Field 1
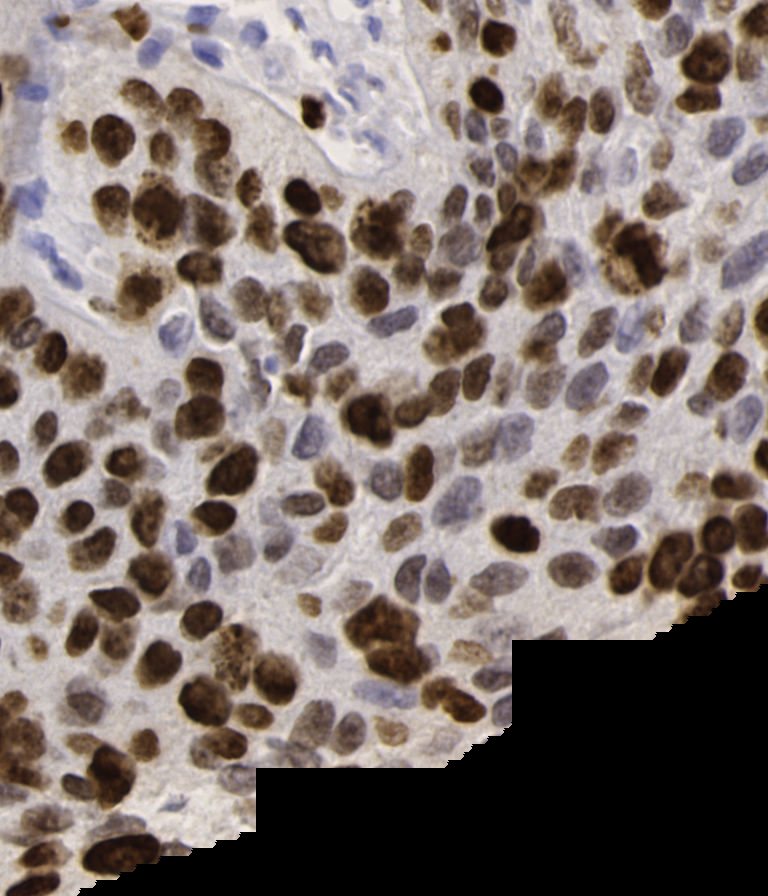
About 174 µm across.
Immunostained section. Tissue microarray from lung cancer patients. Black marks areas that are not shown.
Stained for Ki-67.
The region was marked as tumor.
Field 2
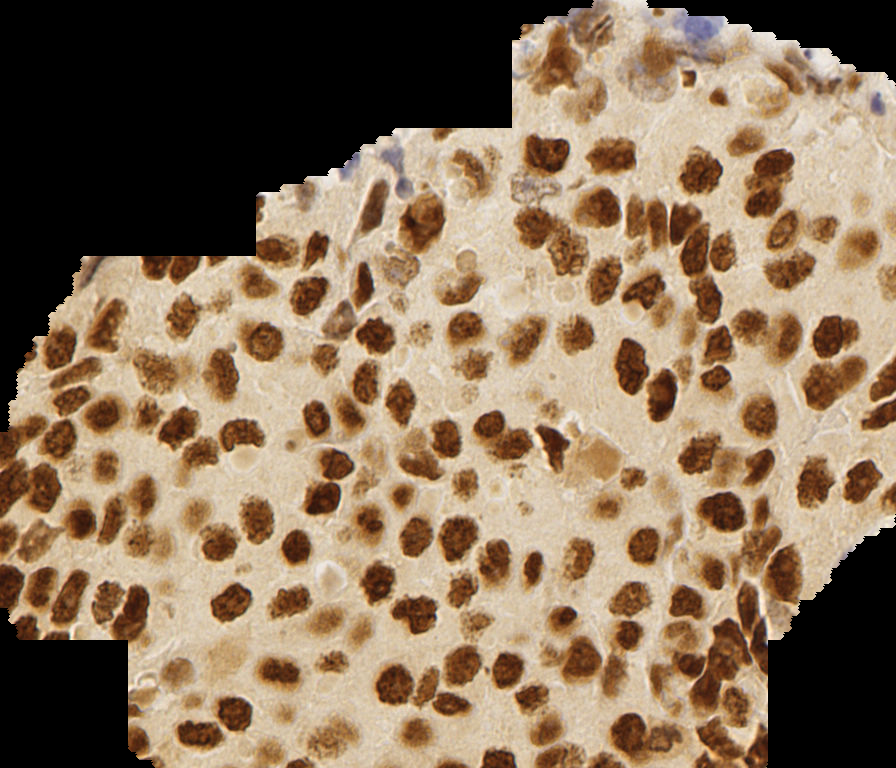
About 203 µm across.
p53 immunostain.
The field consists mainly of tumor.